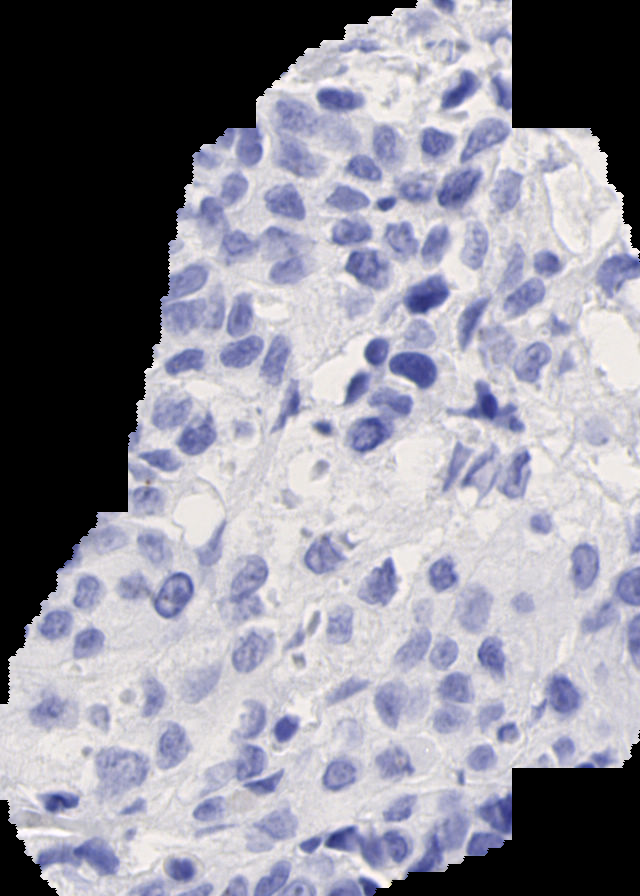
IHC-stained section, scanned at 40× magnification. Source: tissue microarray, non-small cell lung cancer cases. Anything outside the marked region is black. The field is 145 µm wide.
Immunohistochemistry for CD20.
Predominantly tumor tissue.